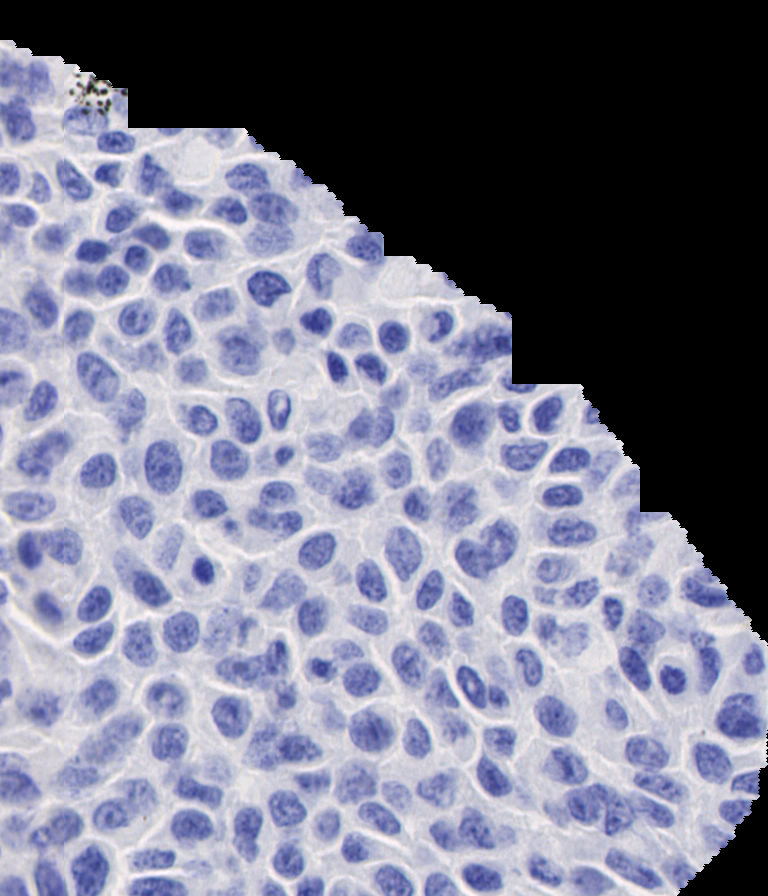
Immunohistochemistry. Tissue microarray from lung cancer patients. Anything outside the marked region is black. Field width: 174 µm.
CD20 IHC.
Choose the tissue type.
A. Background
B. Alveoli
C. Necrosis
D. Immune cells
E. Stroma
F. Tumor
F. Tumor